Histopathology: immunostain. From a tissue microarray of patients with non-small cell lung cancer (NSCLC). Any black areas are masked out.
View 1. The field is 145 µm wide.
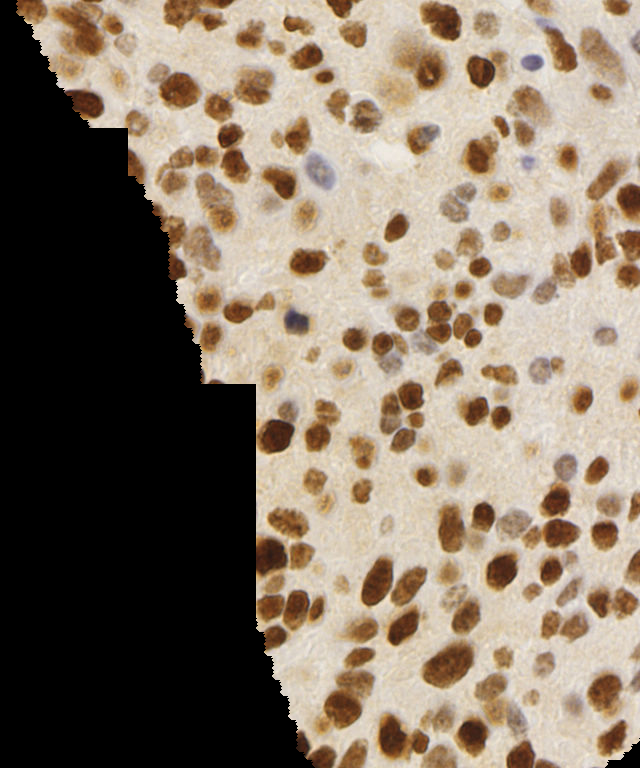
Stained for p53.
Predominantly tumor tissue.
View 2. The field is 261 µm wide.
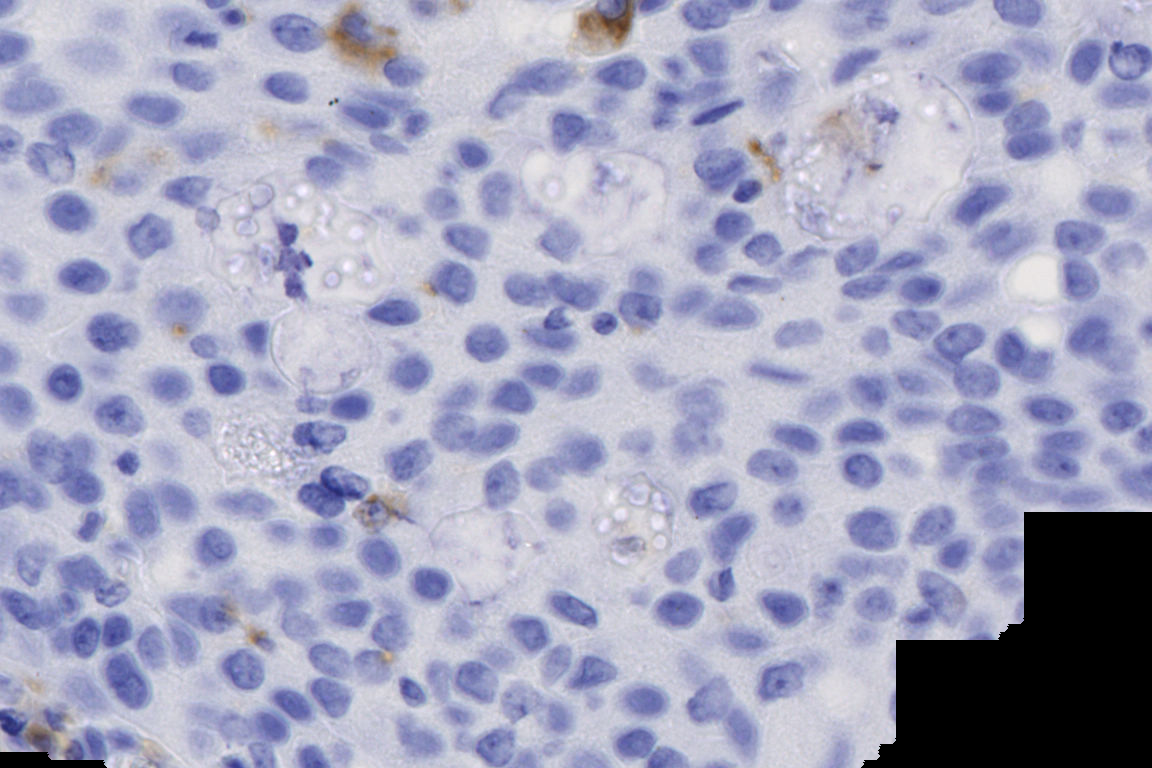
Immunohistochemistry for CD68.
Tumor tissue.